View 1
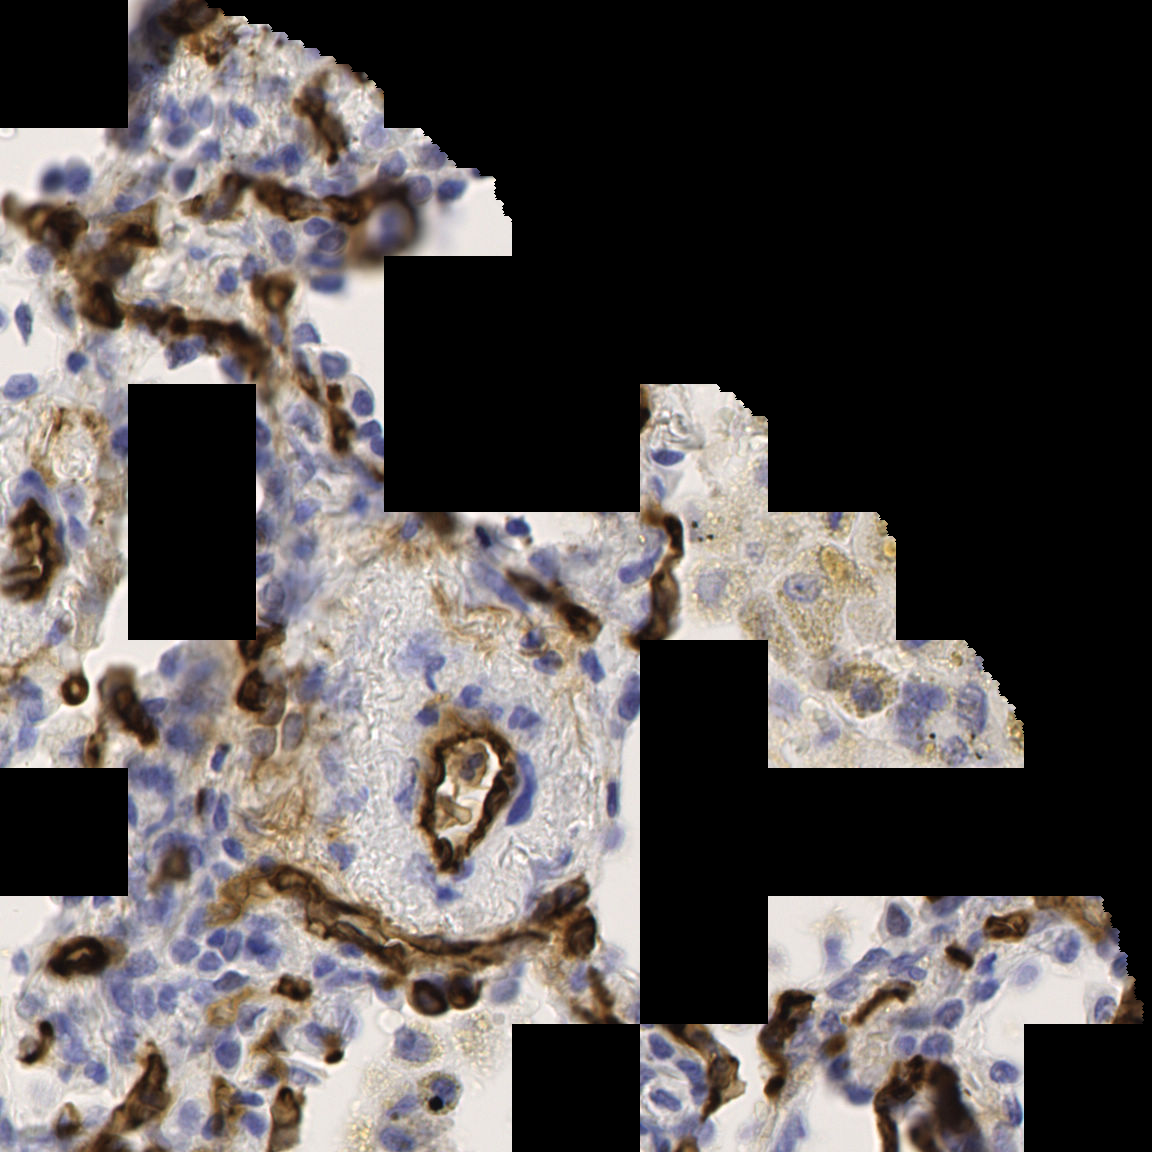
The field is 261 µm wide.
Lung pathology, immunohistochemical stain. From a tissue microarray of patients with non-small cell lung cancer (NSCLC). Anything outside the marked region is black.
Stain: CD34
Tissue: alveoli
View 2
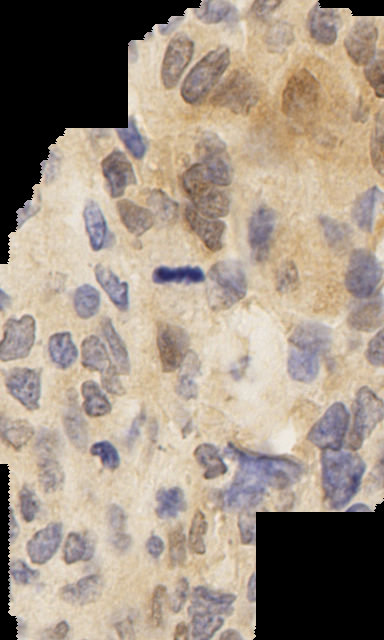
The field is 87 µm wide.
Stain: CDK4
Tissue: tumor